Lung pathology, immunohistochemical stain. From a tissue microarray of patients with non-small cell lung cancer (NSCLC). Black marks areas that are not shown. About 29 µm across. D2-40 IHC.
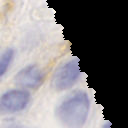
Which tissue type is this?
Alveolar tissue.